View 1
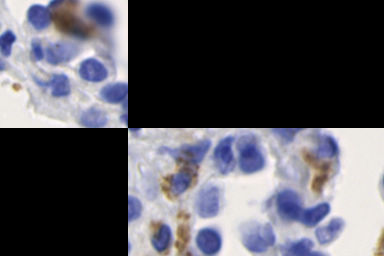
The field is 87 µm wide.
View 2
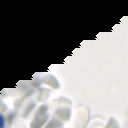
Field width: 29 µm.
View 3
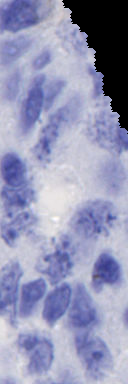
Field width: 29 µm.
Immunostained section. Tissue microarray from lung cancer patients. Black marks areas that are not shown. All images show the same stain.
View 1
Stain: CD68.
The field consists mainly of alveolar tissue.
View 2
Alveolar tissue.
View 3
Tumor cells.